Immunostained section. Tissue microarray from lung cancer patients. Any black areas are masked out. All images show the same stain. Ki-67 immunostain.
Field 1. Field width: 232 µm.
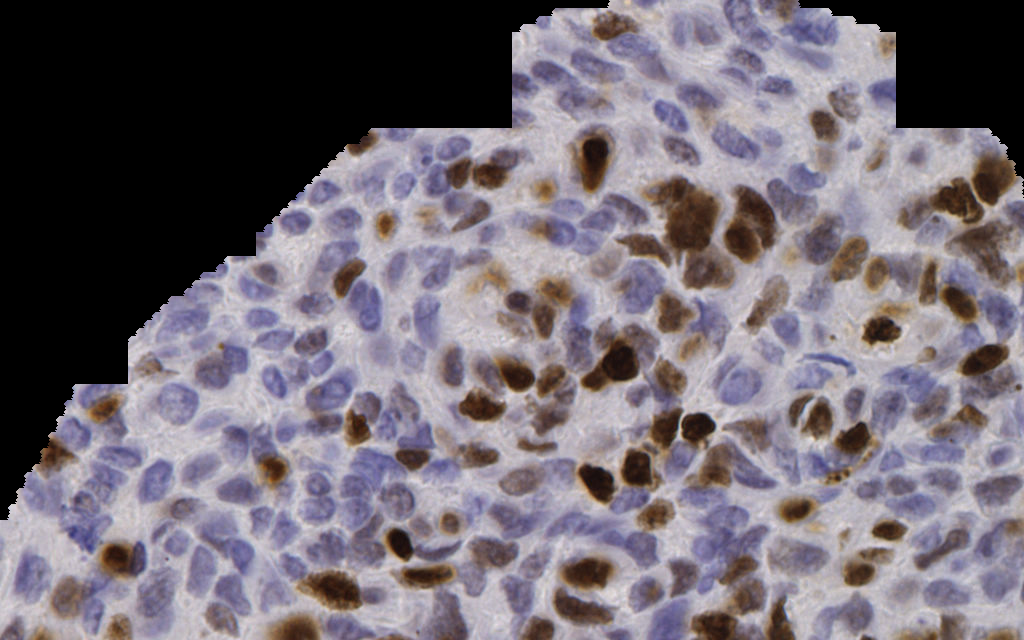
This field shows tumor cells.
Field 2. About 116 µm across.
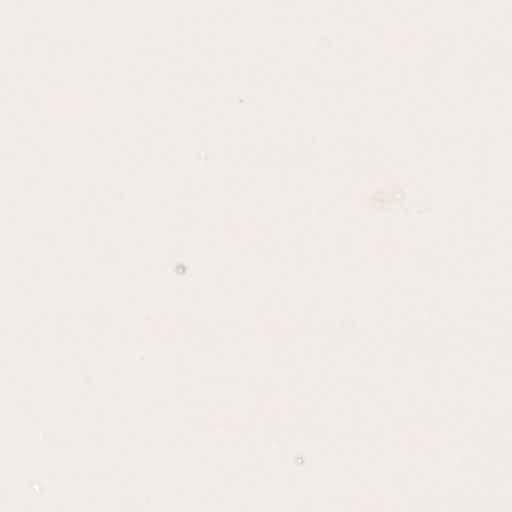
Background.
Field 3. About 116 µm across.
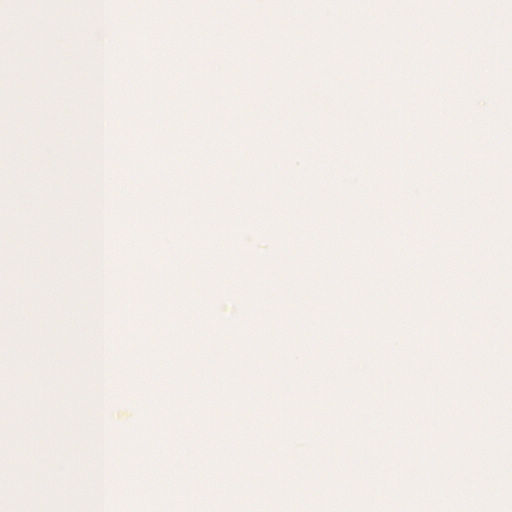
Background.